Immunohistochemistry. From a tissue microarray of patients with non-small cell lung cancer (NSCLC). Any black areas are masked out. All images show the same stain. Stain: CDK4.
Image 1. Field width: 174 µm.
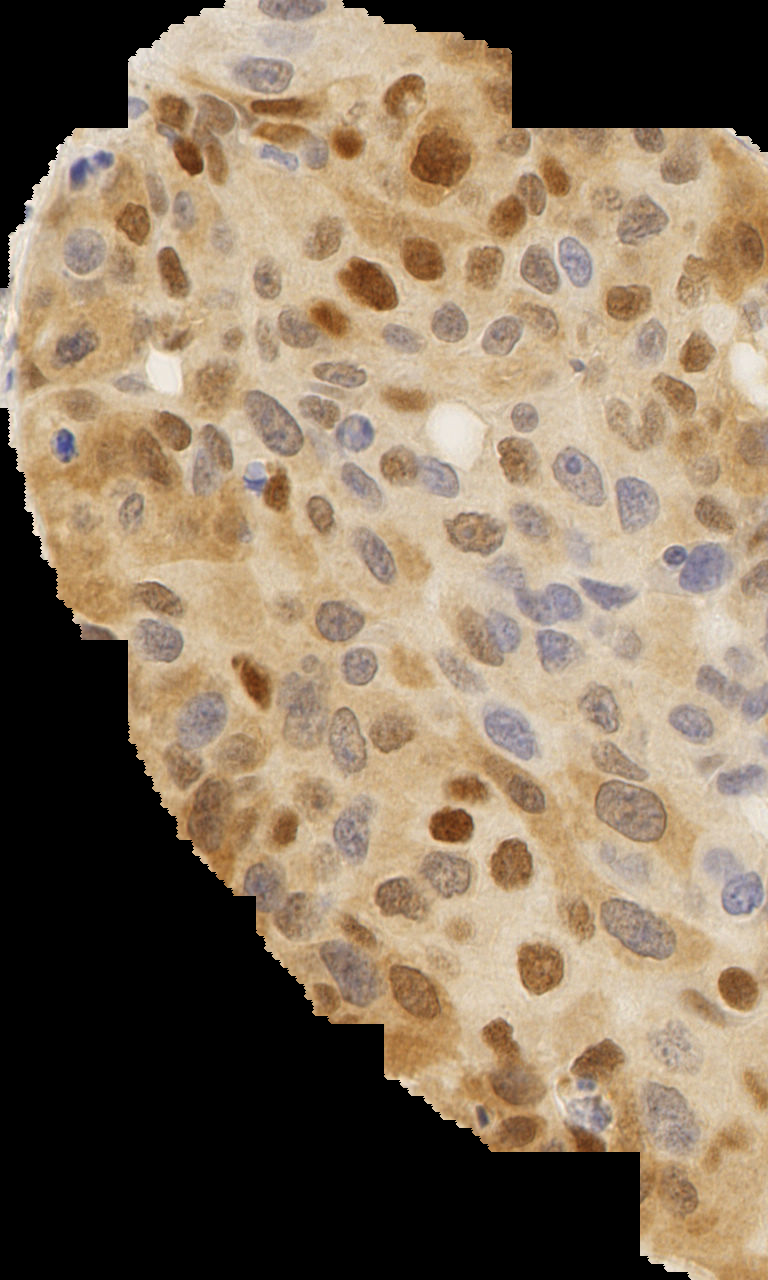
Tissue: tumor
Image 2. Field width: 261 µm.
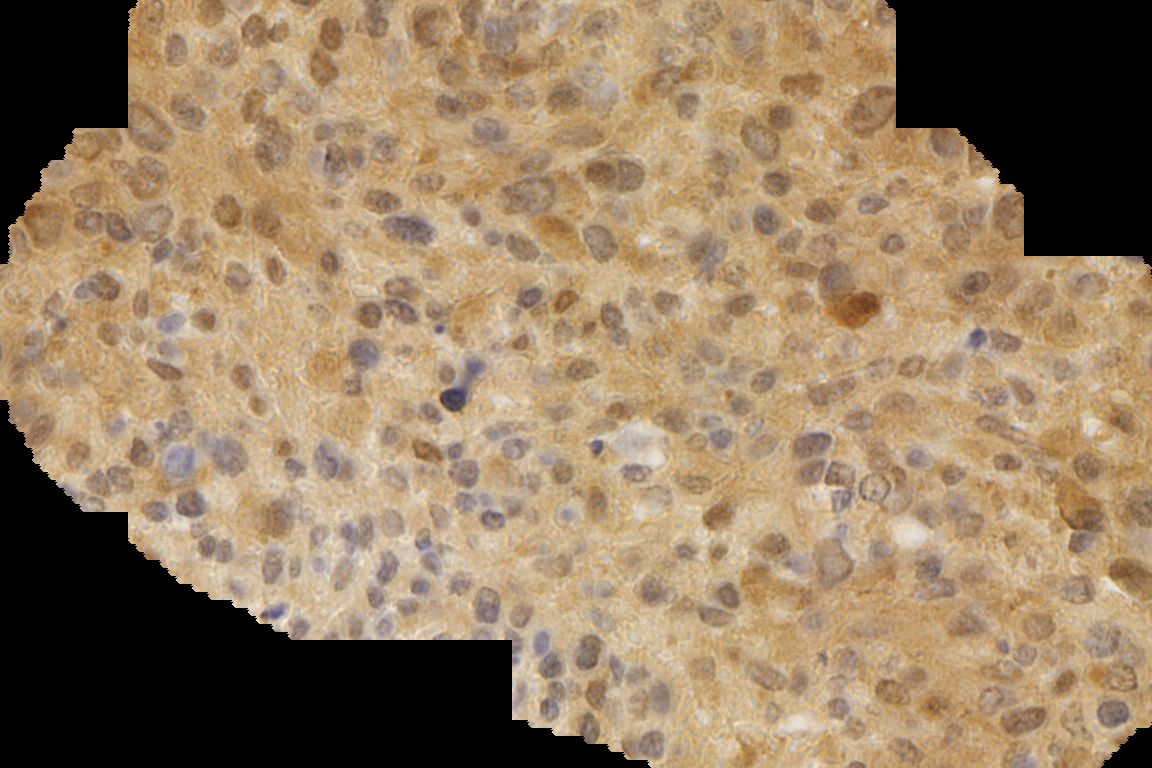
Tissue: tumor
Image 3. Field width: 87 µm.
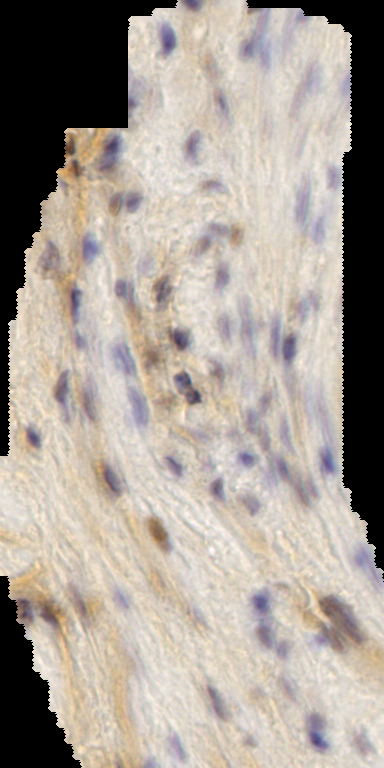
Tissue: stroma